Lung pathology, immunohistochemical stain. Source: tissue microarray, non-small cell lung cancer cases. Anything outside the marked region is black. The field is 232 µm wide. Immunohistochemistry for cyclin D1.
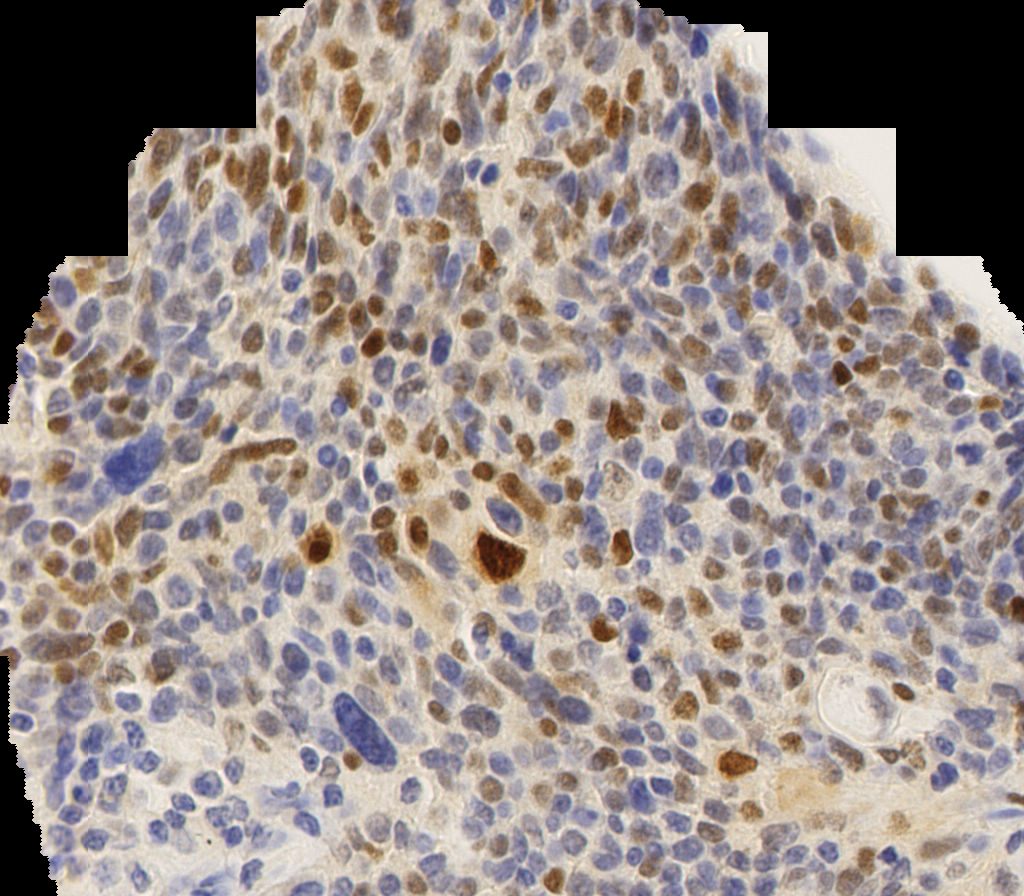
The region was marked as tumor cells.